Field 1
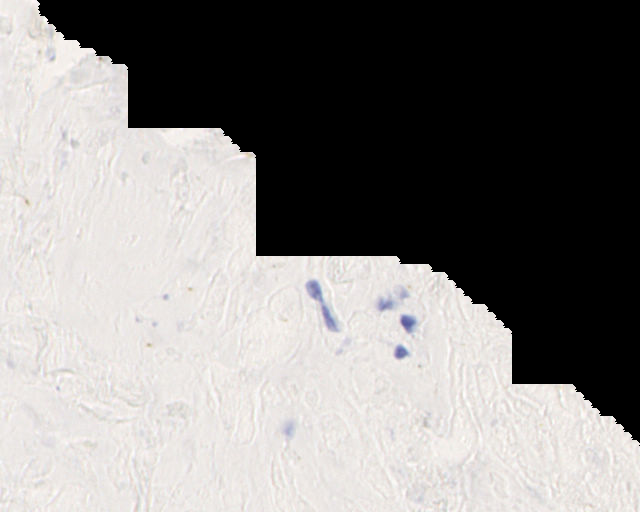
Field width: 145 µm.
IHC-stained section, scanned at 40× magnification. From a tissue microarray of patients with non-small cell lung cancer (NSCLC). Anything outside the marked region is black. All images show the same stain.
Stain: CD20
Tissue: necrosis
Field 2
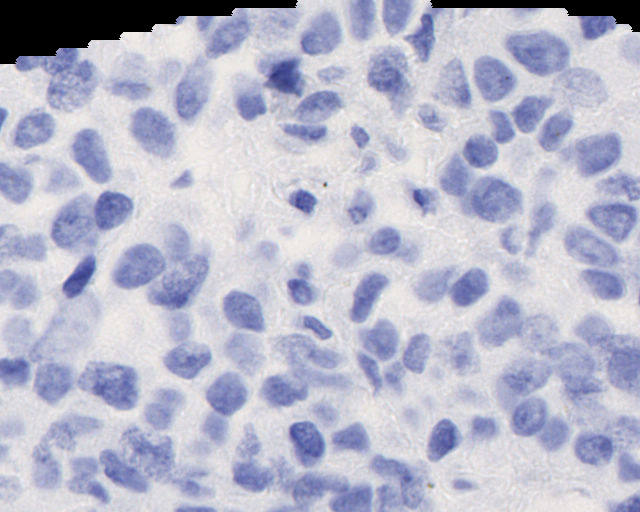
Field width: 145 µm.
Tissue: tumor